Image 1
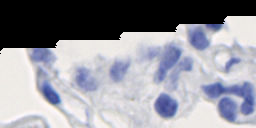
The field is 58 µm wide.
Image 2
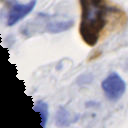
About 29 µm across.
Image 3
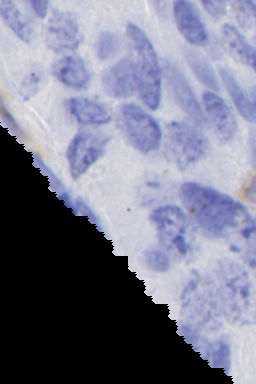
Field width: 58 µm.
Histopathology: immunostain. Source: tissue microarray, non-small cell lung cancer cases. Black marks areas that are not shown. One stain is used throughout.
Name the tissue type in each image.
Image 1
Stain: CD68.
Alveoli.
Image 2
Alveoli.
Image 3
Tumor tissue.